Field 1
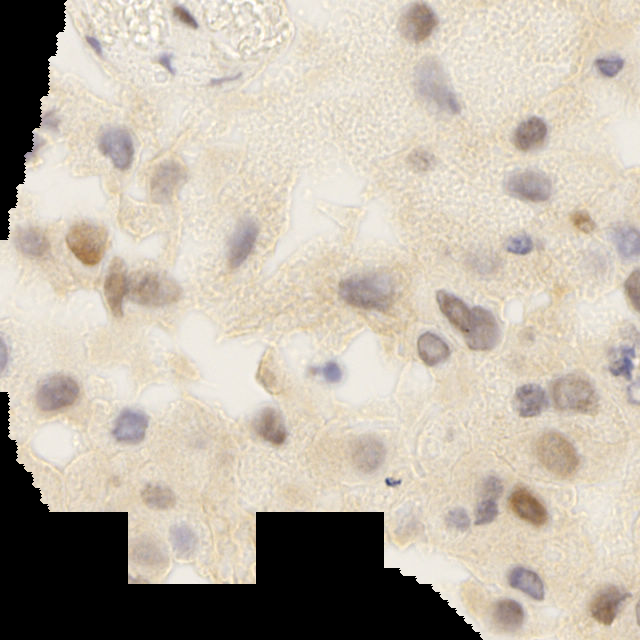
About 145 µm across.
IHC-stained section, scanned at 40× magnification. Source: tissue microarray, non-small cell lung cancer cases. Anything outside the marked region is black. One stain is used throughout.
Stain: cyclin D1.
The field consists mainly of tumor tissue.
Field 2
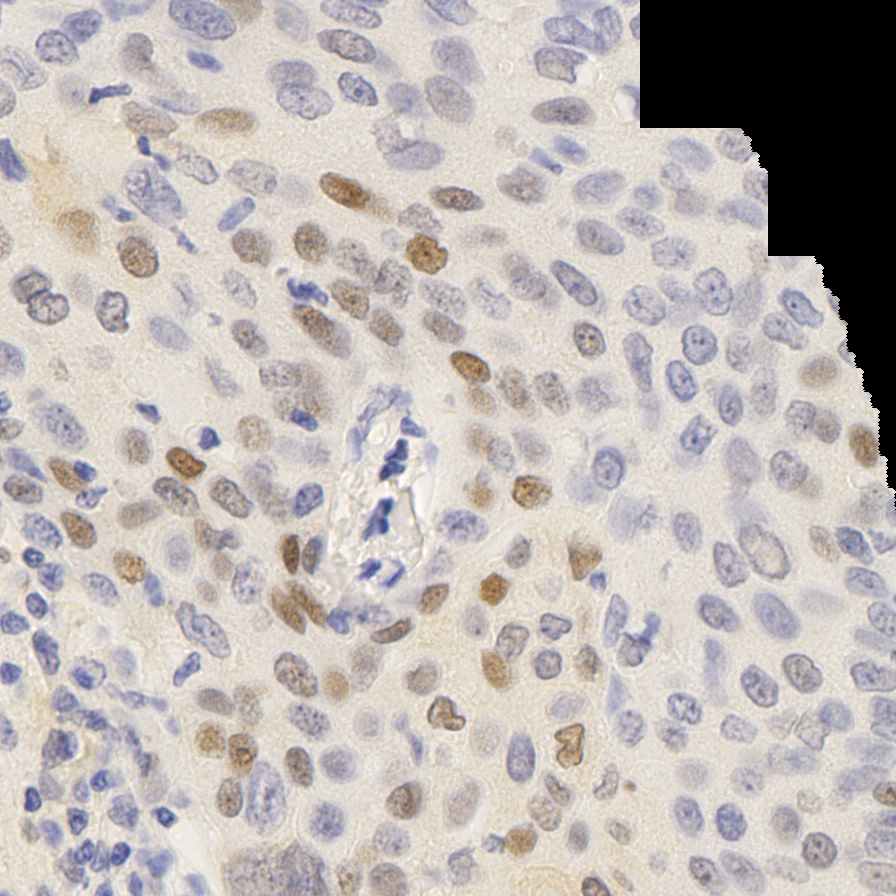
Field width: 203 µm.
Tumor tissue.